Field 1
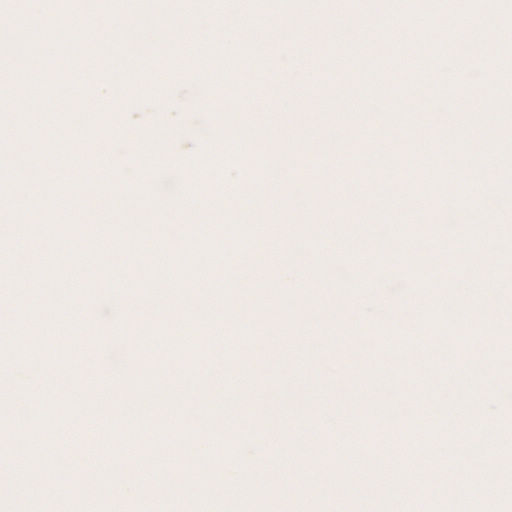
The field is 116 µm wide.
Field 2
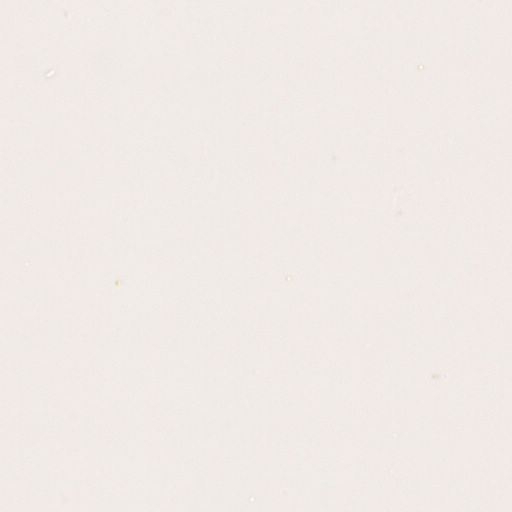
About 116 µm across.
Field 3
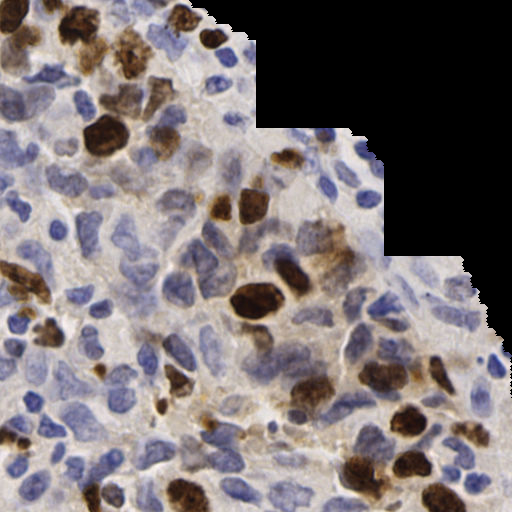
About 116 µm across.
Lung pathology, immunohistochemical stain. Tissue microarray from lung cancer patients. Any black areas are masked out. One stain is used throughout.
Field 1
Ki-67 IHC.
{"tissue": "background"}
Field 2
{"tissue": "background"}
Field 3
{"tissue": "tumor"}